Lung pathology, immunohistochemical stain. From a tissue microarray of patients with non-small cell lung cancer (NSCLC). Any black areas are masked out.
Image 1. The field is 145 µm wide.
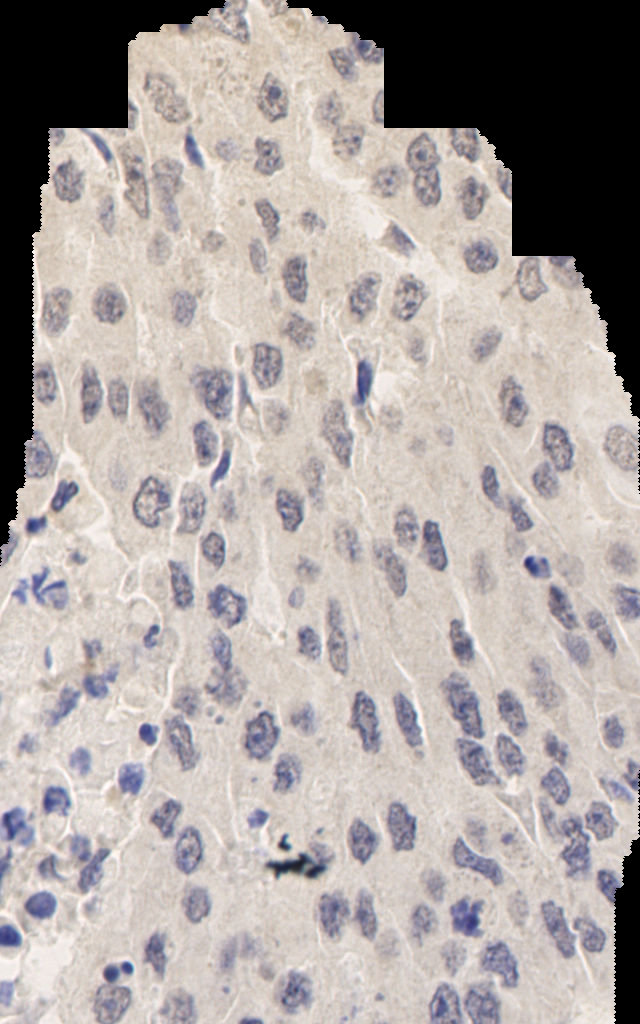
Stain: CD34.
This field shows tumor tissue.
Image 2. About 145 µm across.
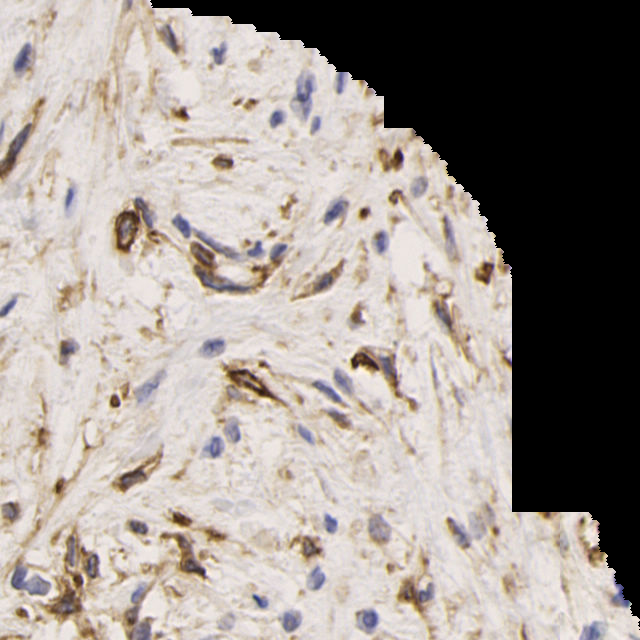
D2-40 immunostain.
Tissue type: stroma.